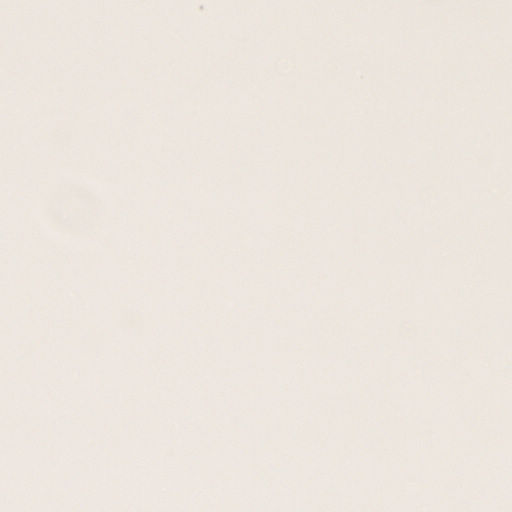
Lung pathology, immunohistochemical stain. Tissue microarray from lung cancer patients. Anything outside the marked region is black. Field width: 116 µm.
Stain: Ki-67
Tissue: background